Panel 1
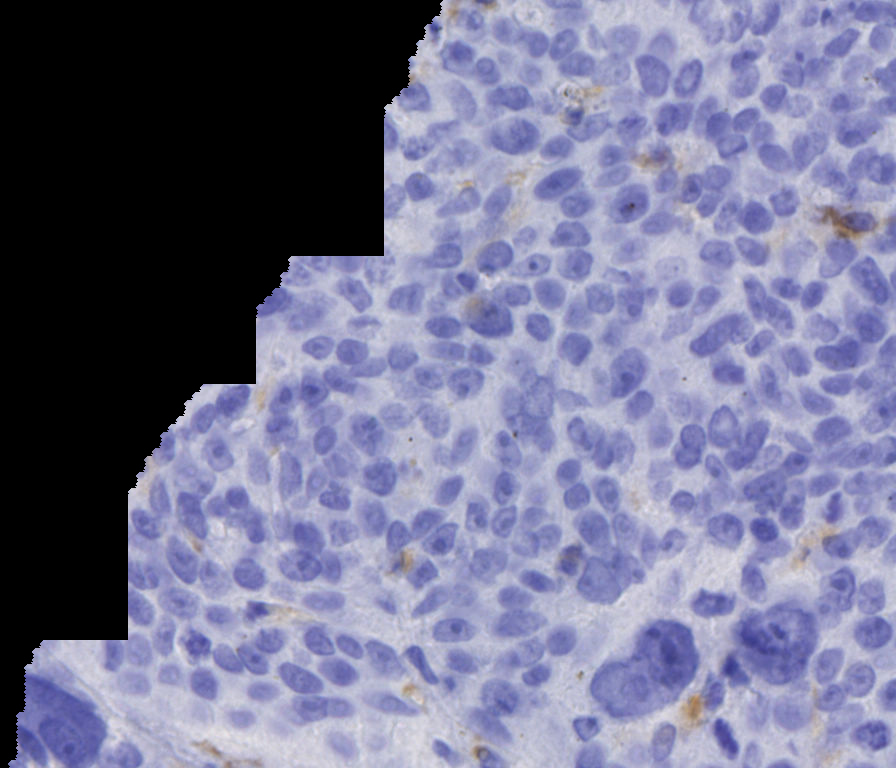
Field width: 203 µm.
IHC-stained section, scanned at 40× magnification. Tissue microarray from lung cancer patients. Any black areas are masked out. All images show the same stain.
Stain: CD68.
The field consists mainly of tumor tissue.
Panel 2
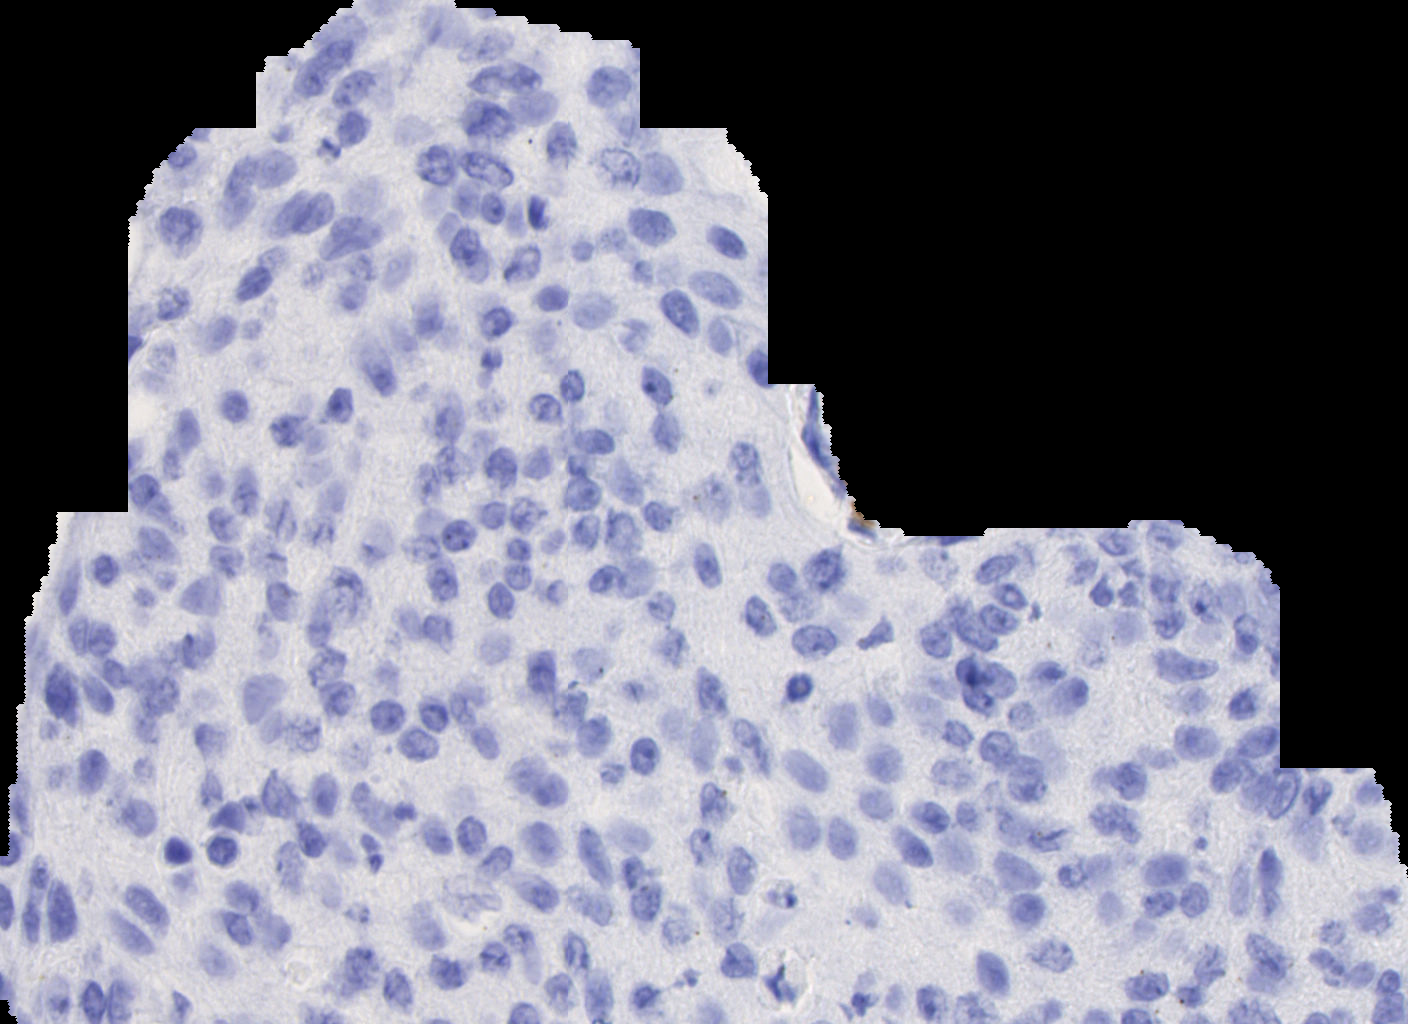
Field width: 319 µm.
Tissue type: tumor tissue.
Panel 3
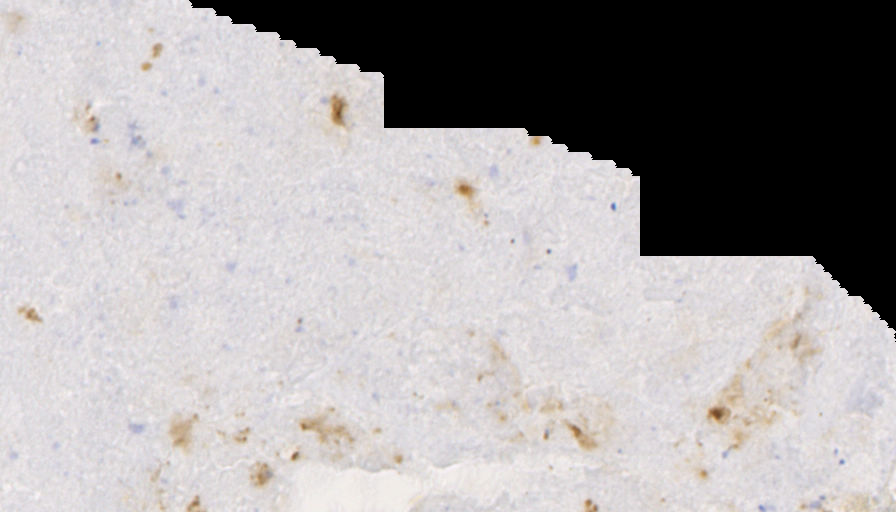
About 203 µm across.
Necrotic tissue.